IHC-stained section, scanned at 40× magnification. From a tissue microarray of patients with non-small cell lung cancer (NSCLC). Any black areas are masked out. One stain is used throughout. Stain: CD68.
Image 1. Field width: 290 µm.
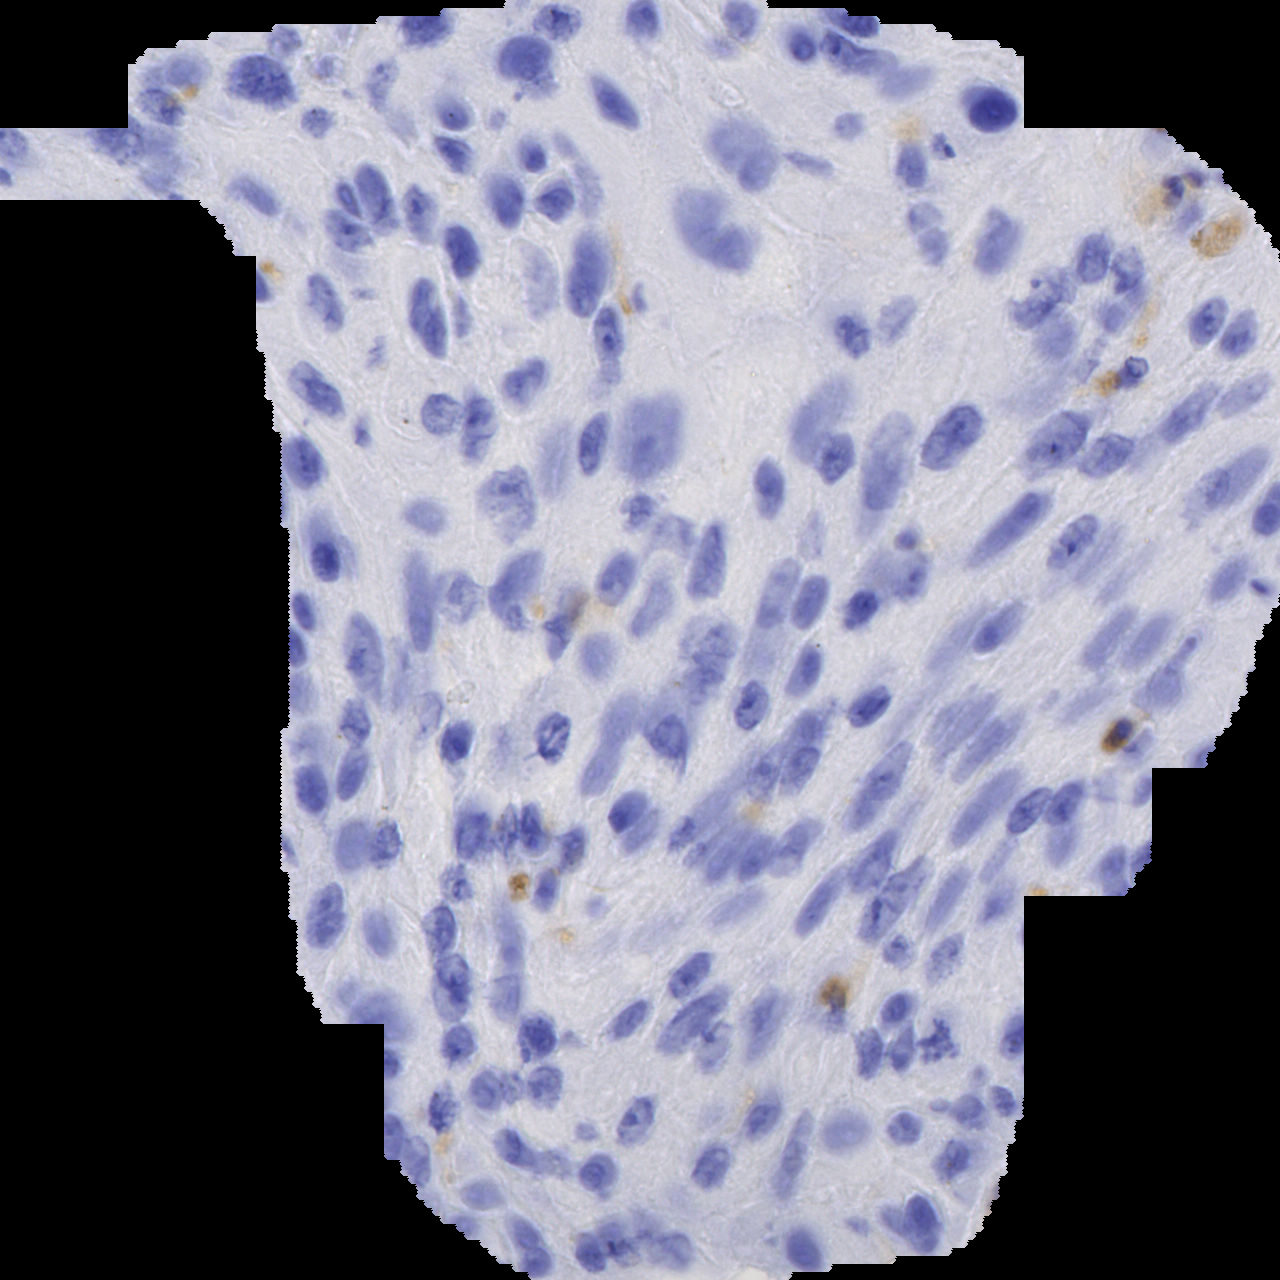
Predominantly tumor cells.
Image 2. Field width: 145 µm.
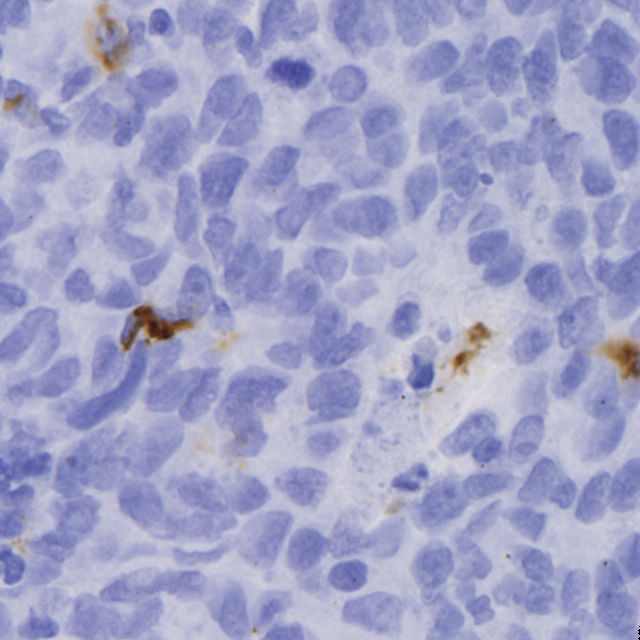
Tissue type: tumor cells.